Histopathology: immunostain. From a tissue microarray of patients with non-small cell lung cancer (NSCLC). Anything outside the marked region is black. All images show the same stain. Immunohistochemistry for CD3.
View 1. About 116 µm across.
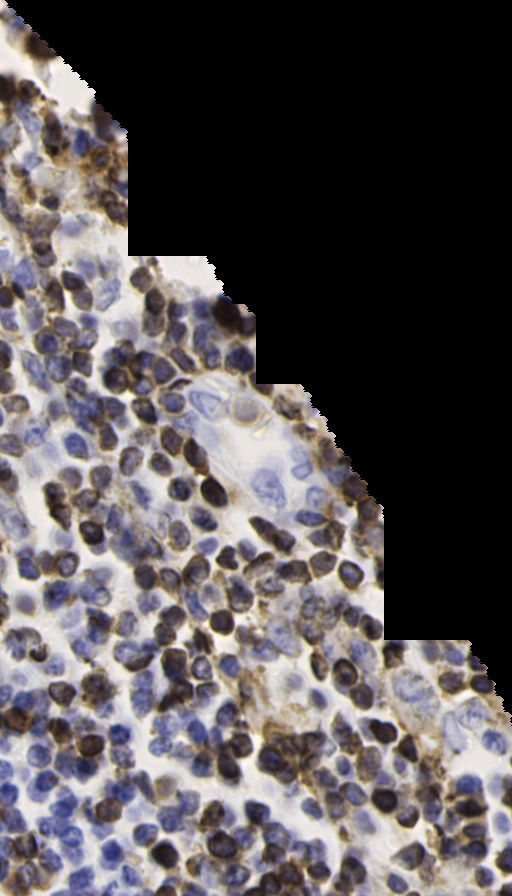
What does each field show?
Immune cells.
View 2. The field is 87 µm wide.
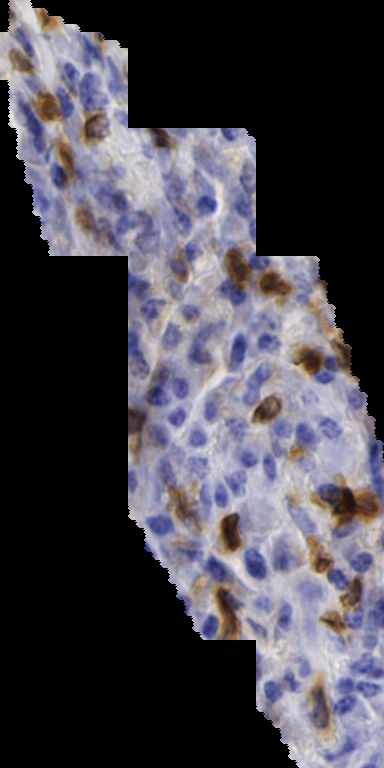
Immune cells.
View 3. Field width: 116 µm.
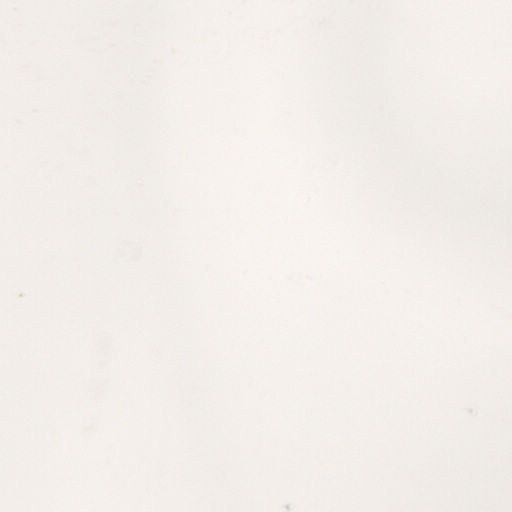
Background.